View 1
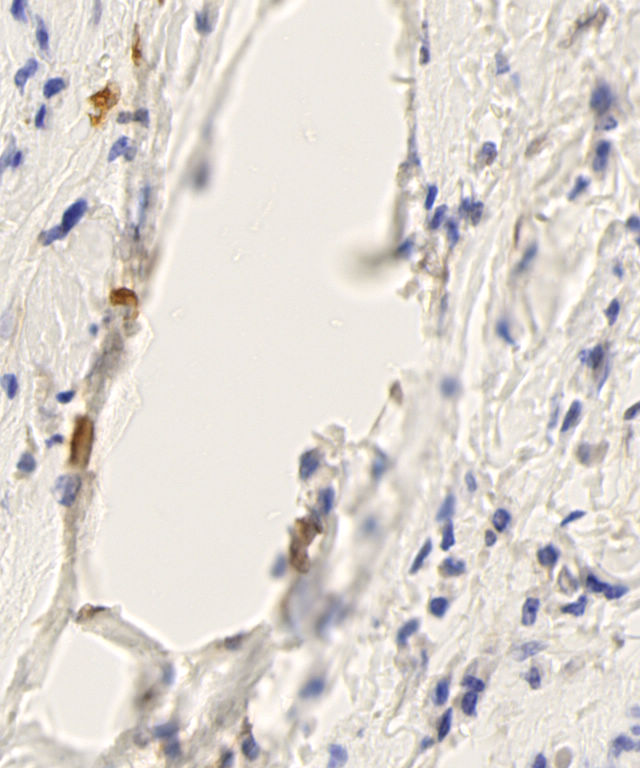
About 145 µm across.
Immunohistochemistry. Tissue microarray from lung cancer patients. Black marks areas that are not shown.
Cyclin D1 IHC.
The region was marked as stroma.
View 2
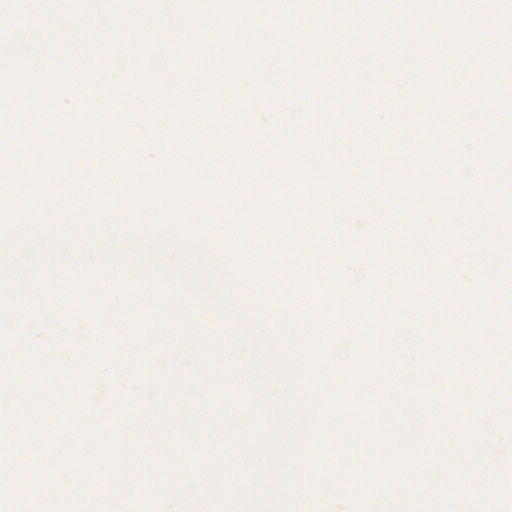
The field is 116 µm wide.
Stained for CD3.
Background.